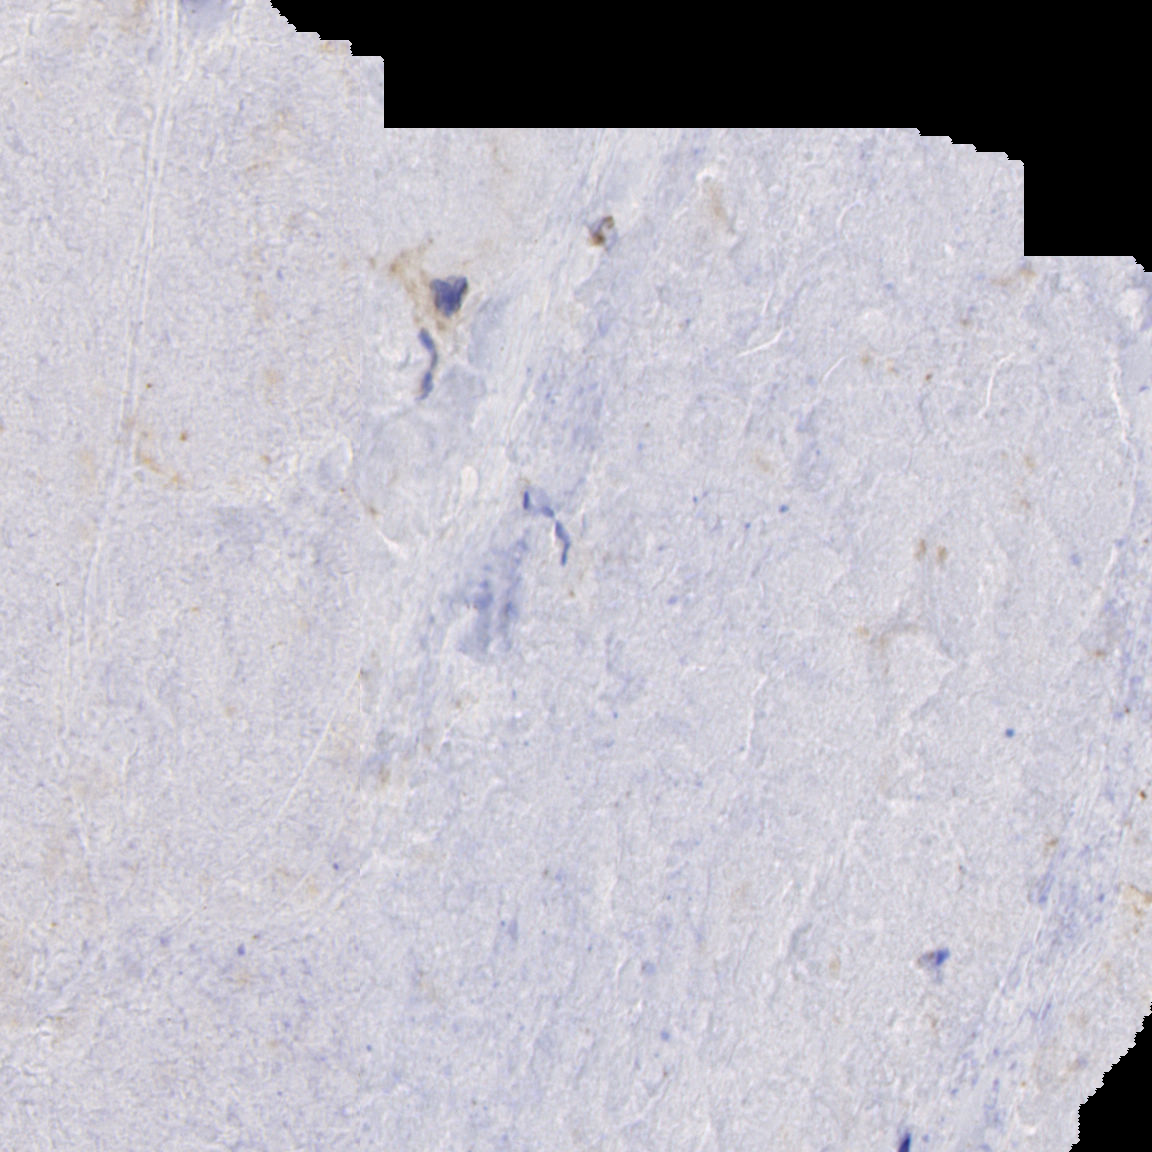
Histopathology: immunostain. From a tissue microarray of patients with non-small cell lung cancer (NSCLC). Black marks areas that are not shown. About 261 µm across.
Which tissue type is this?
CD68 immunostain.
Necrosis.